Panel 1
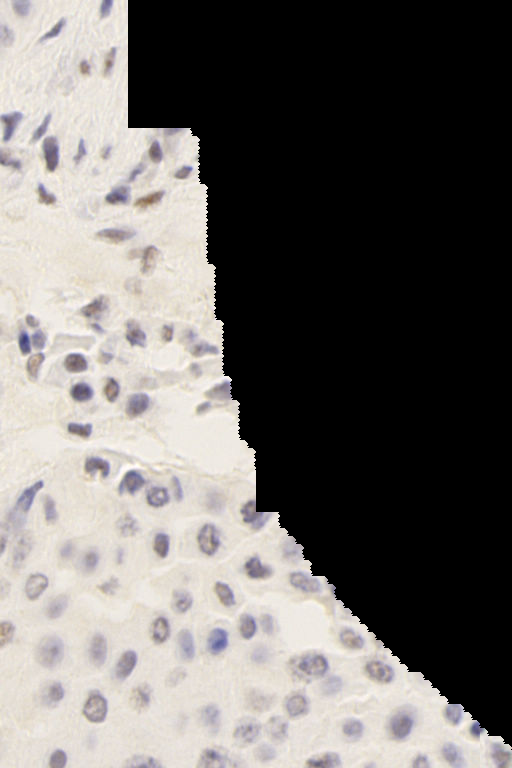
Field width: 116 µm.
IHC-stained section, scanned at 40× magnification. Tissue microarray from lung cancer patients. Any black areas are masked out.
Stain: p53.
This field shows tumor.
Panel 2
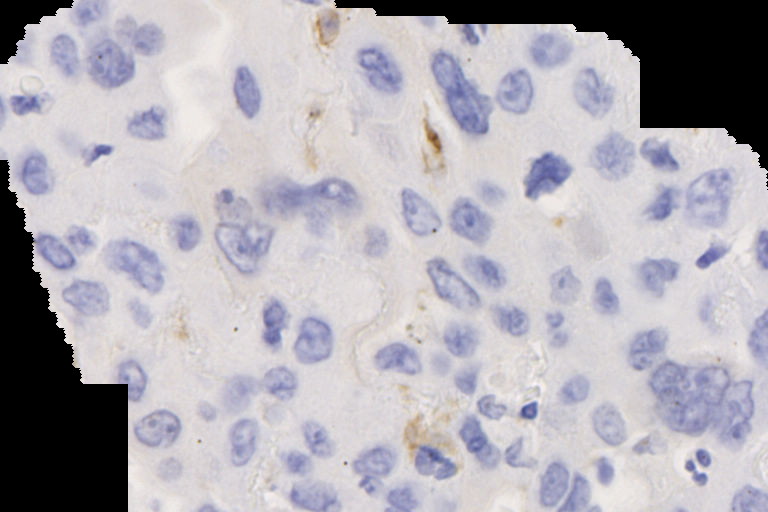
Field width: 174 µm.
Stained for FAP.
This field shows tumor.